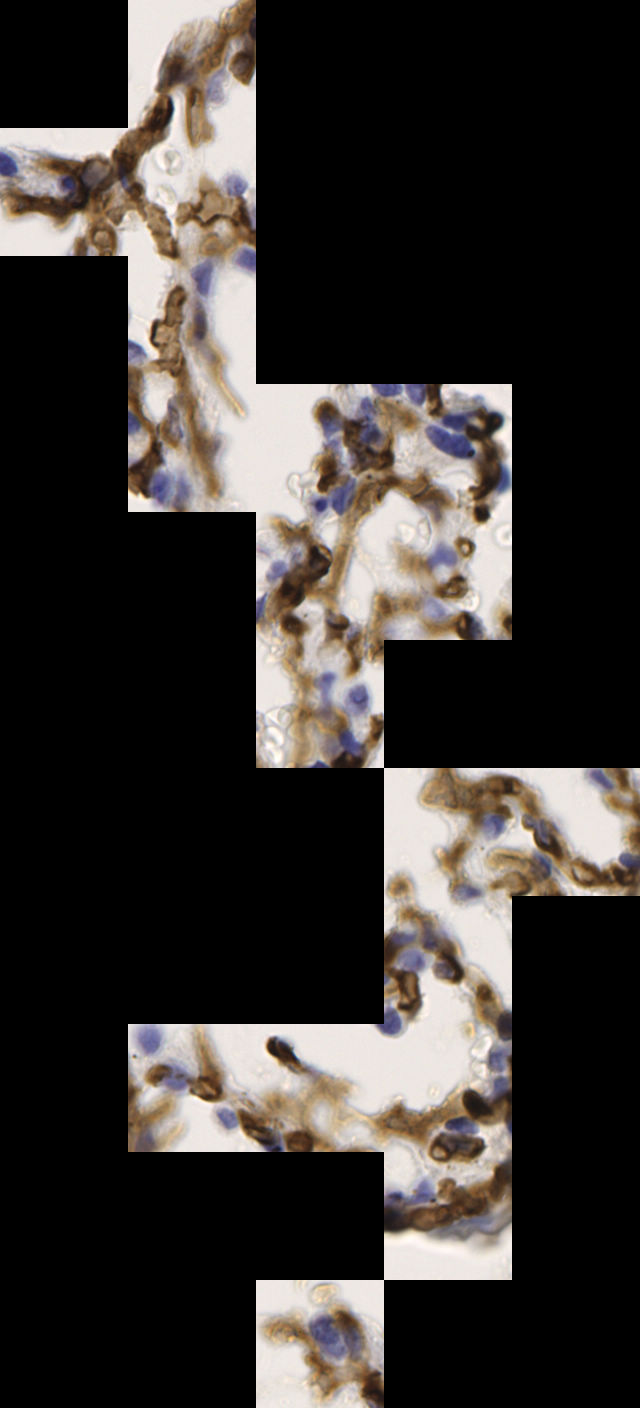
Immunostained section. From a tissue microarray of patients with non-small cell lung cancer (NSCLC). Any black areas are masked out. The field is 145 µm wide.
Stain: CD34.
Predominantly alveoli.